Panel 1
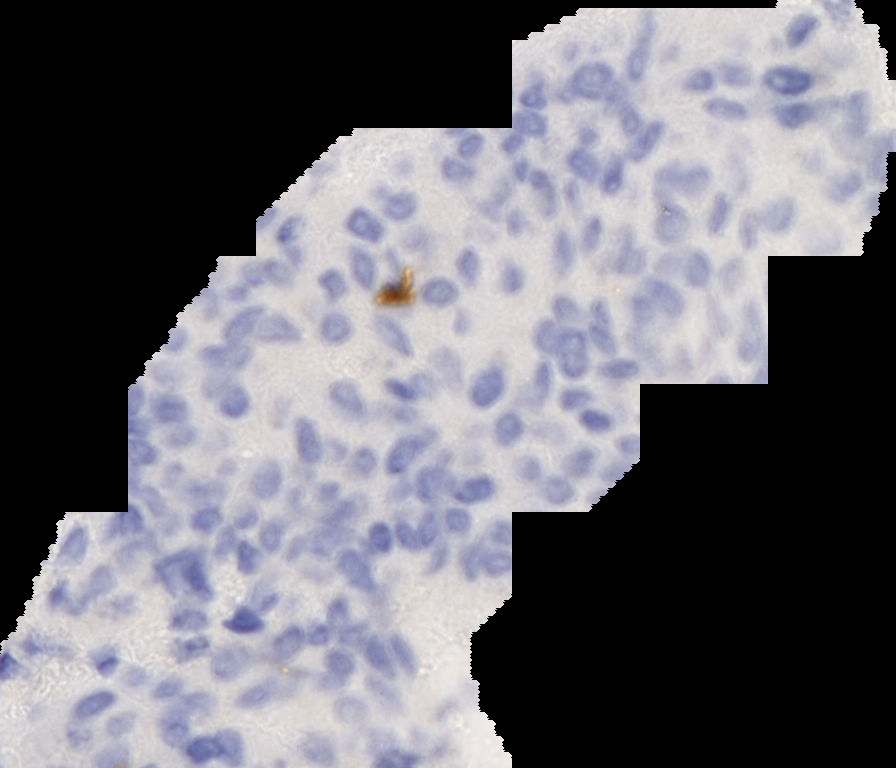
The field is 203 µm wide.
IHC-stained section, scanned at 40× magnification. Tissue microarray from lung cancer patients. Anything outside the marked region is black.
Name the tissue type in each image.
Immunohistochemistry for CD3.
Tumor cells.
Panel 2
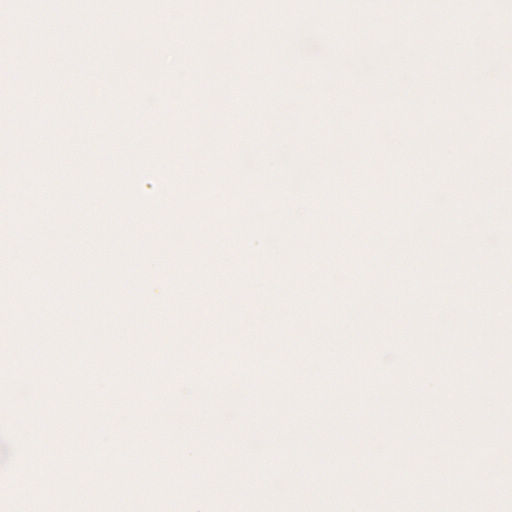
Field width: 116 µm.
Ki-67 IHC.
Background.